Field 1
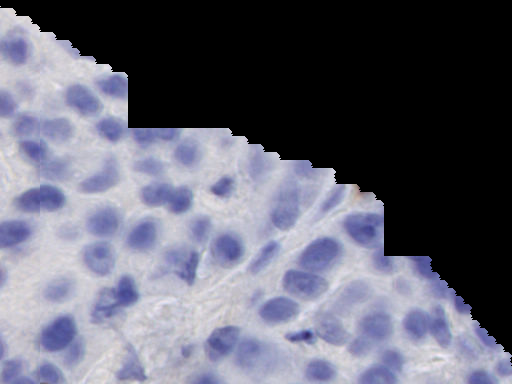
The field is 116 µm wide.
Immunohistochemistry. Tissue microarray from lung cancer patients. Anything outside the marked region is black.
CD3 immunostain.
The field consists mainly of tumor.
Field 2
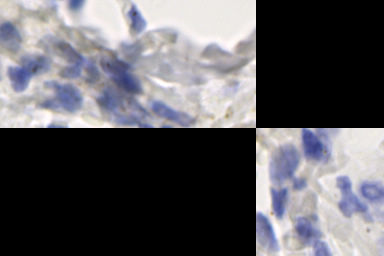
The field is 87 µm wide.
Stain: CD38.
Alveoli.
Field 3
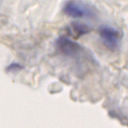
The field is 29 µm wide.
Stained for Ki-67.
Tissue type: alveoli.
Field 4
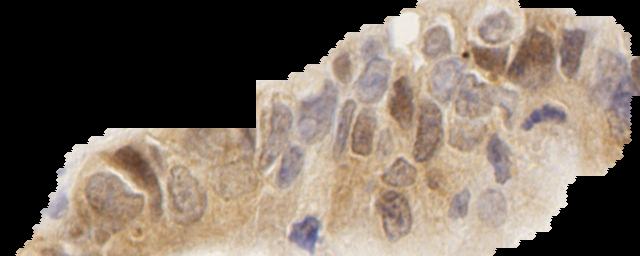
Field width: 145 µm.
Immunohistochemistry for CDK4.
Tissue type: tumor.